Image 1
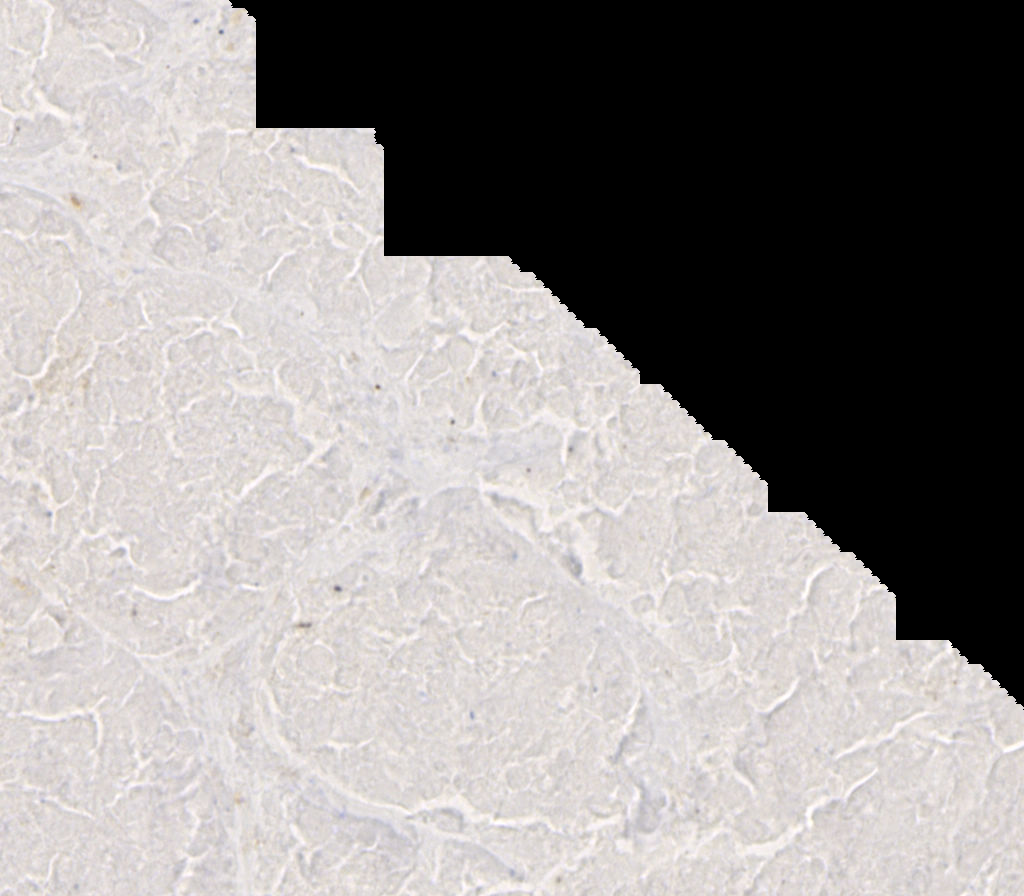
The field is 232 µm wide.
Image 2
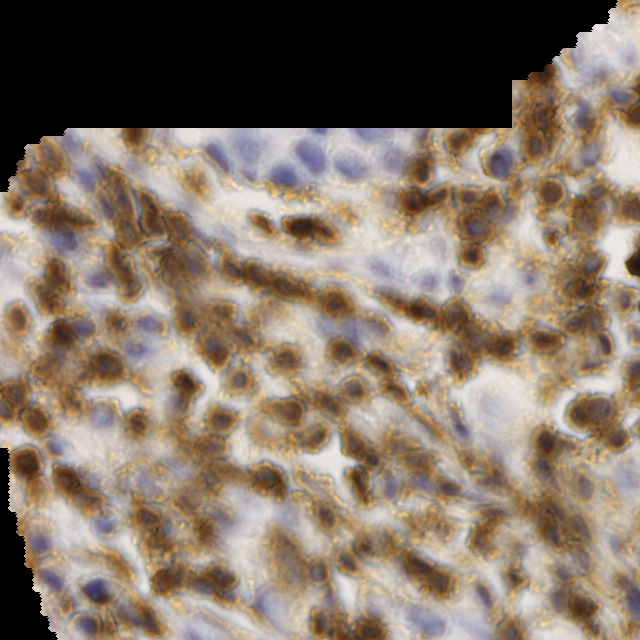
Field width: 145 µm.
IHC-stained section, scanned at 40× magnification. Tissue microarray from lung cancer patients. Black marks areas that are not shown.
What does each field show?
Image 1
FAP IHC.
Necrotic tissue.
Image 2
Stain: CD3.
Immune cells.